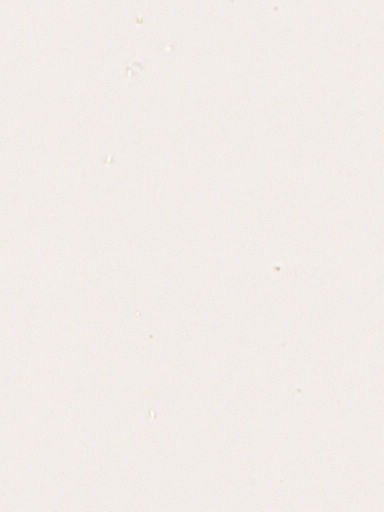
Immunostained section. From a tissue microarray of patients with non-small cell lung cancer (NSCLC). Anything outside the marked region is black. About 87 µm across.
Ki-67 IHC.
Background.